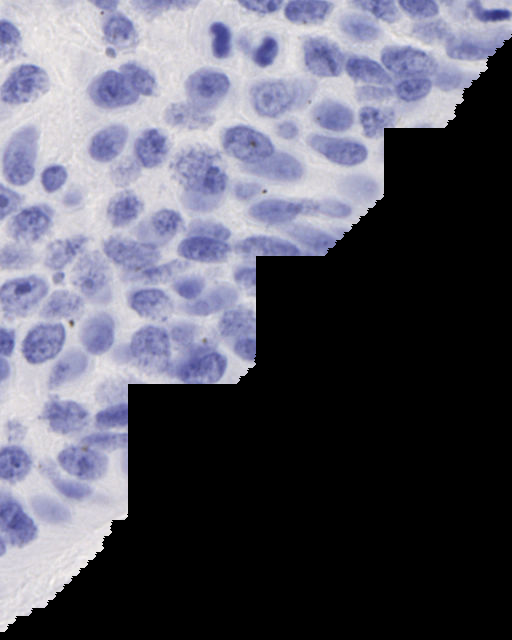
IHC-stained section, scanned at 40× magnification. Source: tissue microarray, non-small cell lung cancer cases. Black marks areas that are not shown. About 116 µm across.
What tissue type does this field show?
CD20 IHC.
Tumor tissue.